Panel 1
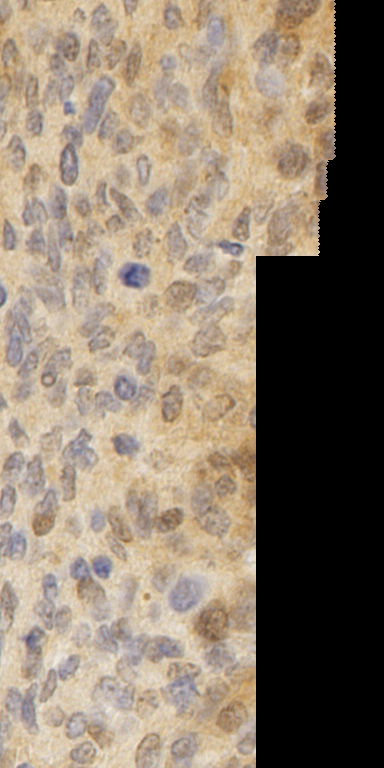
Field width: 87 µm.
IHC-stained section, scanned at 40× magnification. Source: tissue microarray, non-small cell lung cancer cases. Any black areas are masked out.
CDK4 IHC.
Tumor cells.
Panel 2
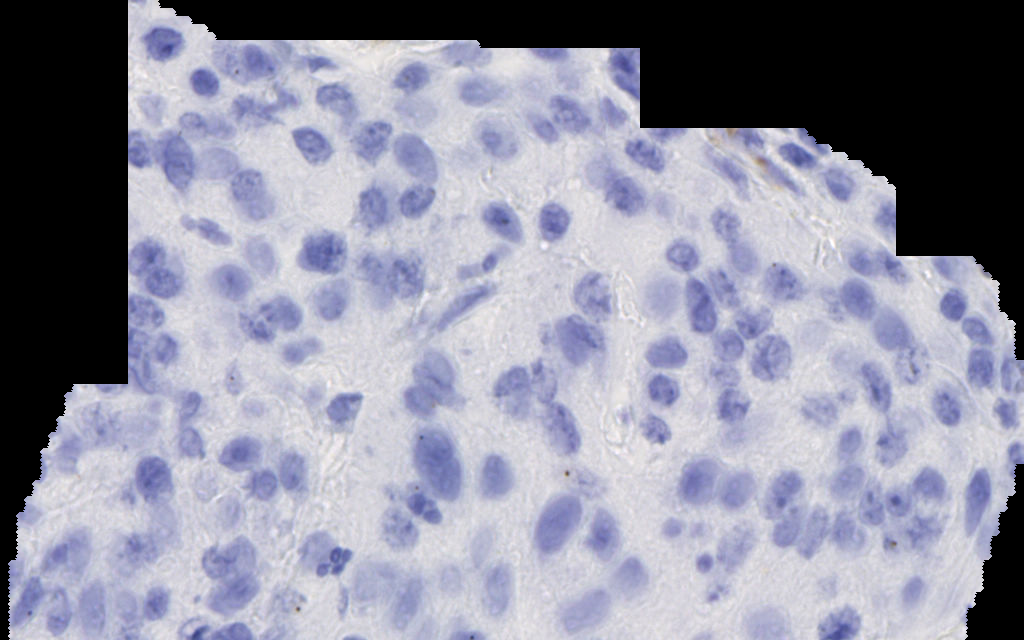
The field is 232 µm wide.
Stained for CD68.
The region was marked as tumor cells.
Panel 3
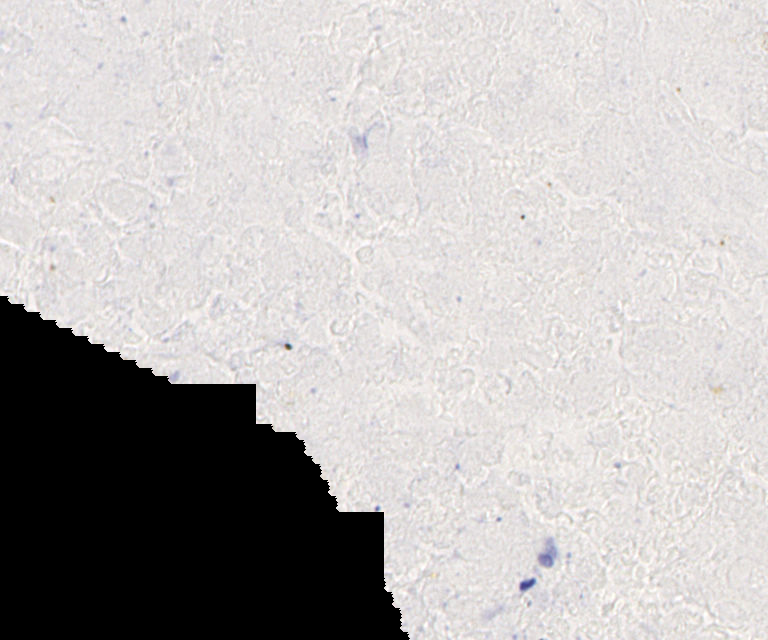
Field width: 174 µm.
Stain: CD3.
The field consists mainly of necrosis.
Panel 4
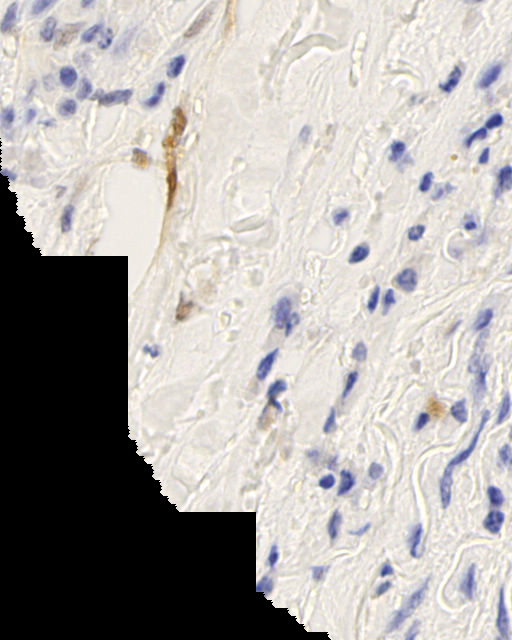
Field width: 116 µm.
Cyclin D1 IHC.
Stromal tissue.